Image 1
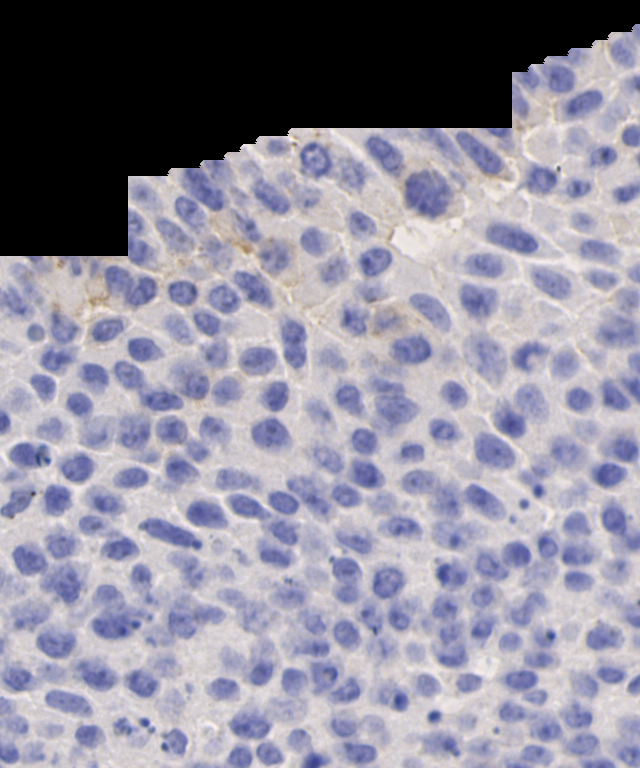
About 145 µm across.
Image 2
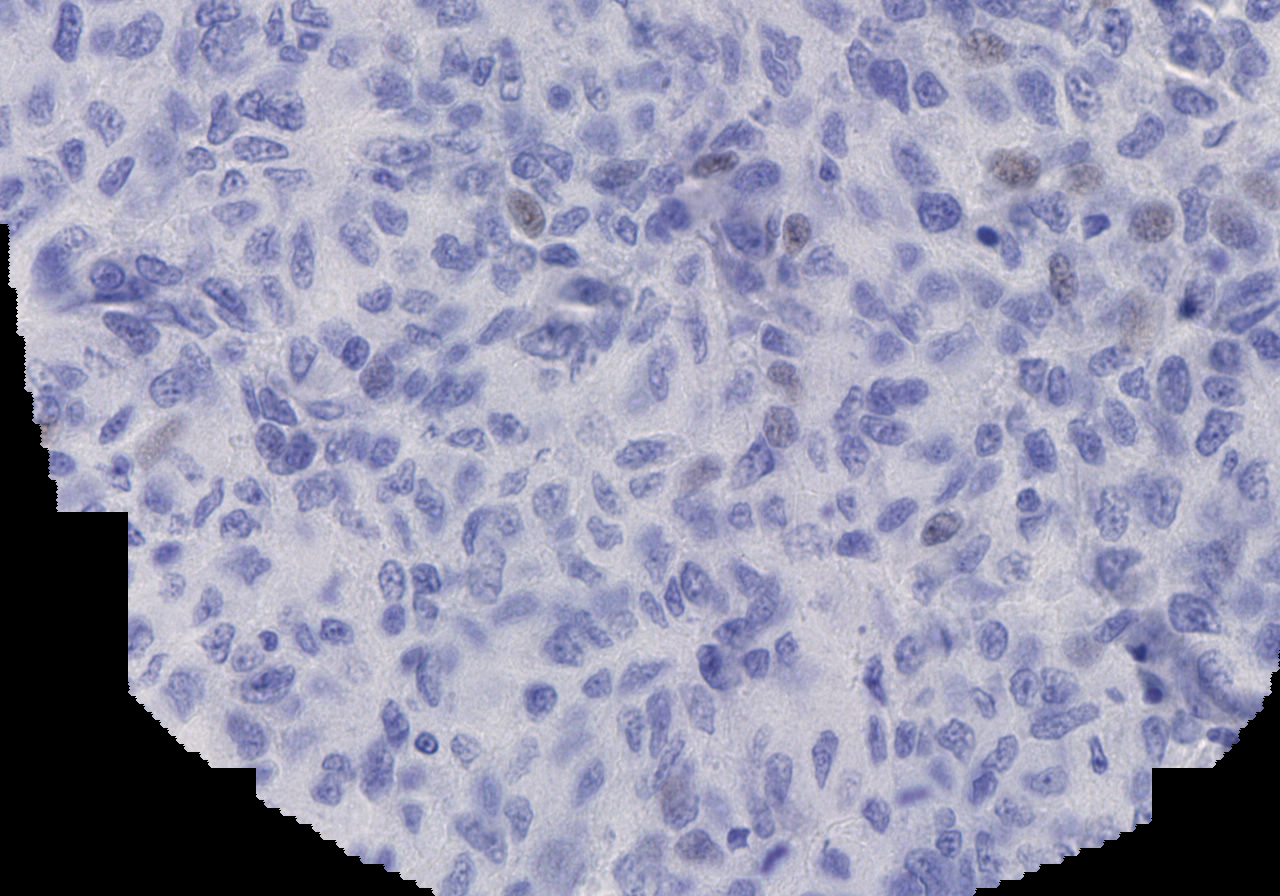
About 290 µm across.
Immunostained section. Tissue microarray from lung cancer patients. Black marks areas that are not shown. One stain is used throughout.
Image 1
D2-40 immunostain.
Tissue type: tumor.
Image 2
Tissue type: tumor.